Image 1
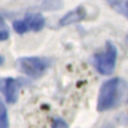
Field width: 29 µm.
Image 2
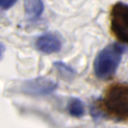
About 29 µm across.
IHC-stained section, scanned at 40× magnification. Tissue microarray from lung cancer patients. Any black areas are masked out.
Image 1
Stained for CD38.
{"tissue": "alveoli"}
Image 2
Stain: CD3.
{"tissue": "alveoli"}